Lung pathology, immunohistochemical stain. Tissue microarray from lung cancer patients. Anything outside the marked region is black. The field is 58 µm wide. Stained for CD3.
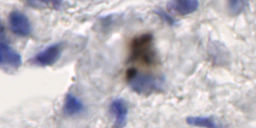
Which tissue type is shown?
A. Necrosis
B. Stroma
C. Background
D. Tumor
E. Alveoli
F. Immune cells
E. Alveoli